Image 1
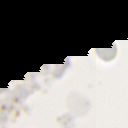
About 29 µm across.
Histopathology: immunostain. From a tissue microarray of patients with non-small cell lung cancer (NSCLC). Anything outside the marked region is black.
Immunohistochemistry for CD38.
Predominantly alveolar tissue.
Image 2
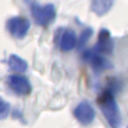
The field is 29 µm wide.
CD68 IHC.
Predominantly alveolar tissue.